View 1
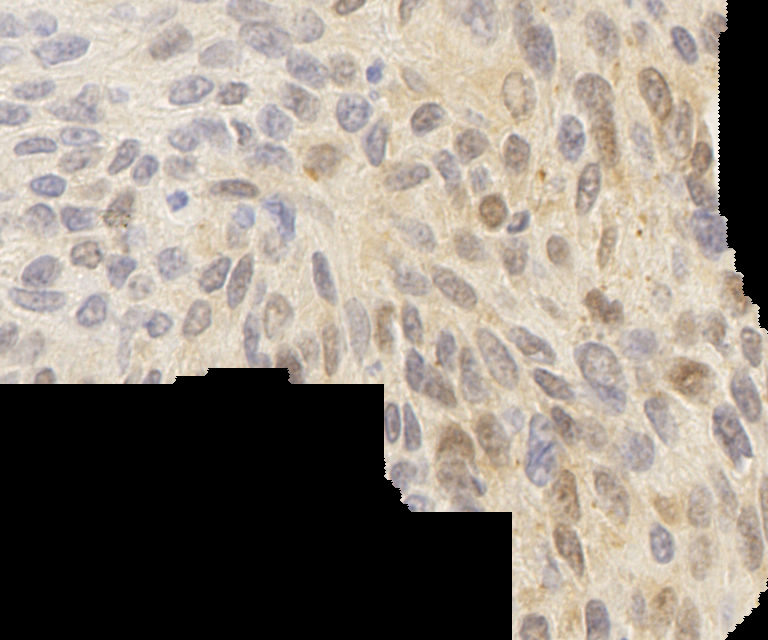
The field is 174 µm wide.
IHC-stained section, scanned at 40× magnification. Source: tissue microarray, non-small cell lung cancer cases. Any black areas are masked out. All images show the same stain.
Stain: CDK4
Tissue: tumor
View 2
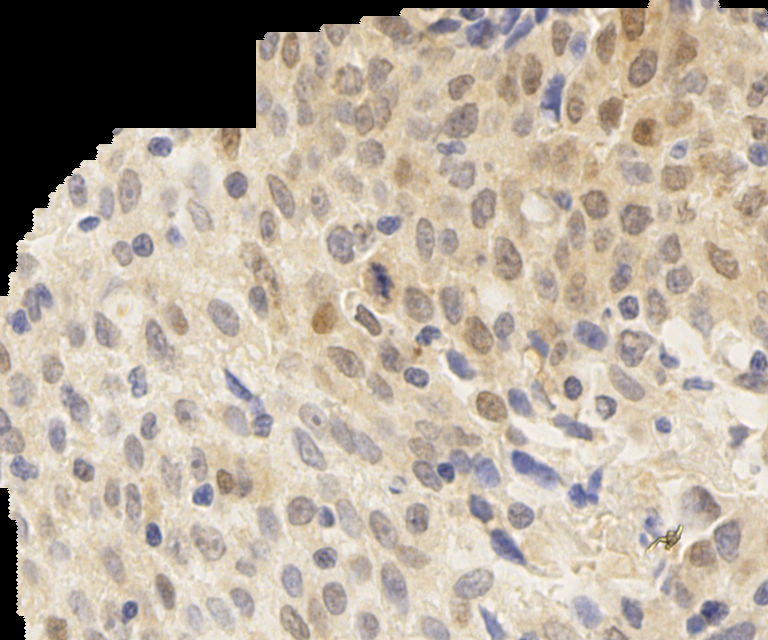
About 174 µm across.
Tissue: tumor
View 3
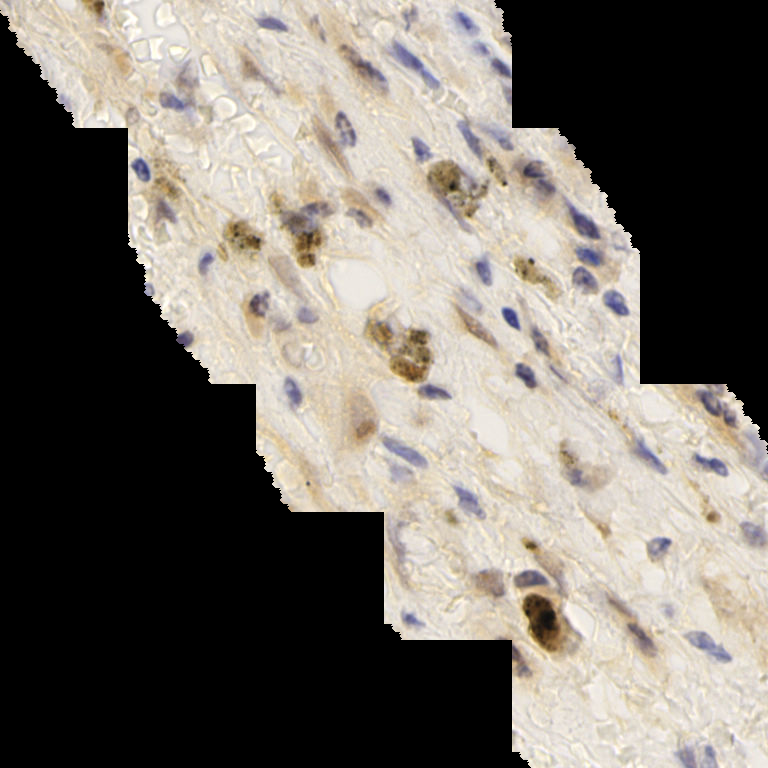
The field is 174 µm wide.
Tissue: stroma